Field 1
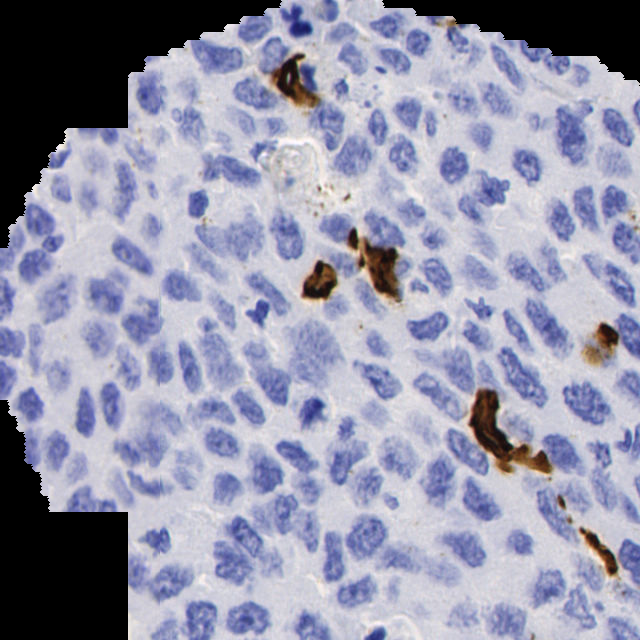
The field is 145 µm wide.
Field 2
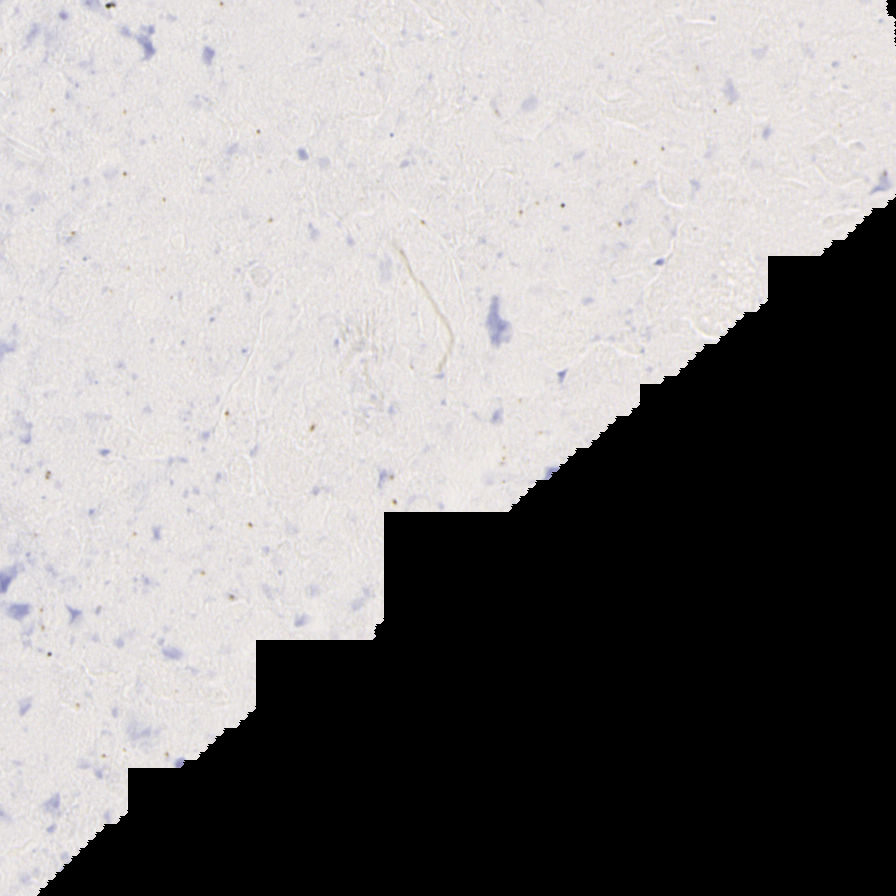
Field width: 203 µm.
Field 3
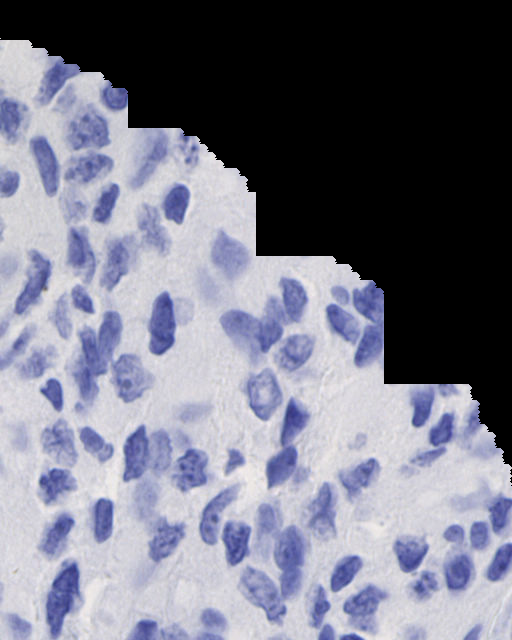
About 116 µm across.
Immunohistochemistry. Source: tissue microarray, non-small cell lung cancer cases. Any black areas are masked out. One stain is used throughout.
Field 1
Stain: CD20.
The field consists mainly of tumor cells.
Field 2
Necrosis.
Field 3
The region was marked as tumor cells.